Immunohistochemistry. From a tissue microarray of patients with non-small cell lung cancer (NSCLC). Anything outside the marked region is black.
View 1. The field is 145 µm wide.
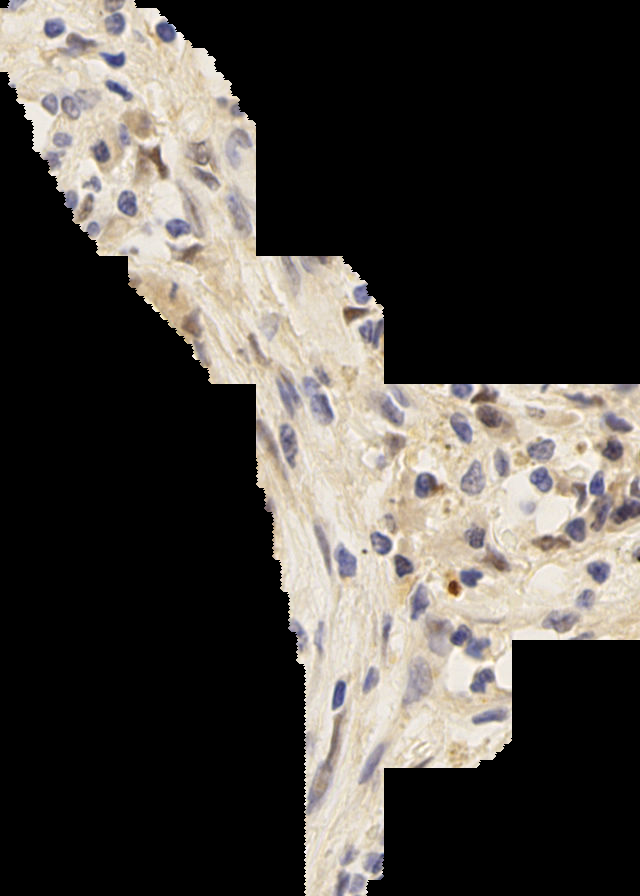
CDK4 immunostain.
The field consists mainly of stroma.
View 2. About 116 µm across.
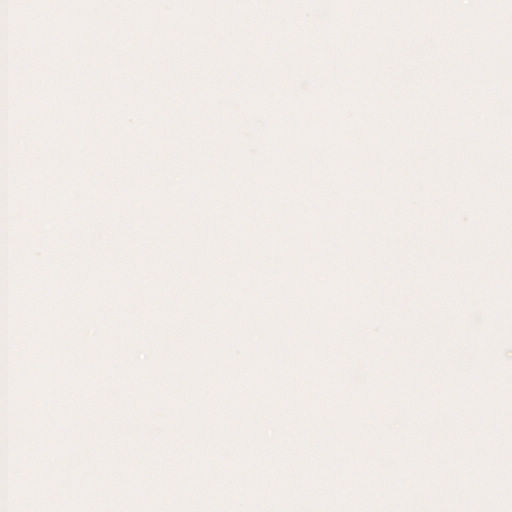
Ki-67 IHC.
Labeled "background".